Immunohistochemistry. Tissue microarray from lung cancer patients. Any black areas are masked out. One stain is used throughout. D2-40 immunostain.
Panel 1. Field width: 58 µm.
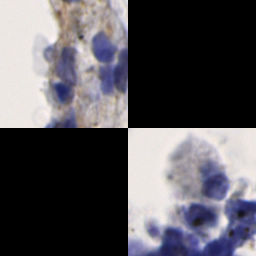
Tissue: alveoli
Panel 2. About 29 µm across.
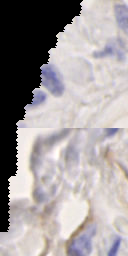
Tissue: alveoli
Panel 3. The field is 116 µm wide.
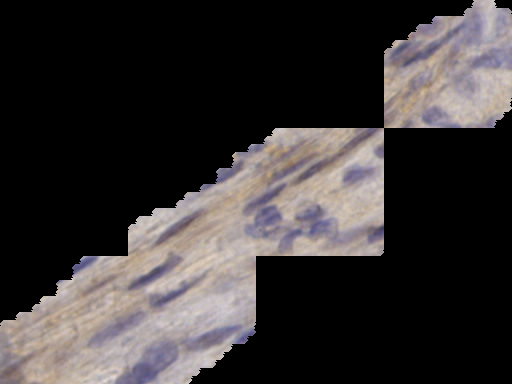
Tissue: stroma